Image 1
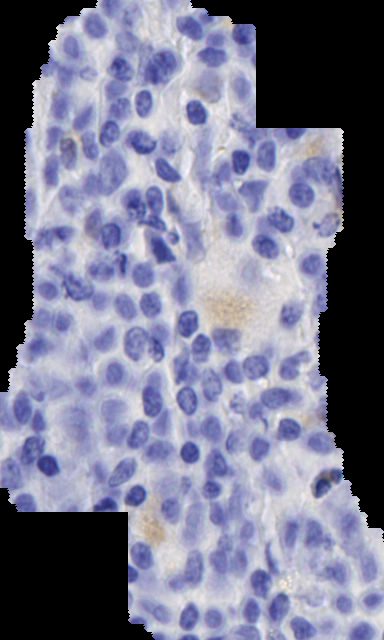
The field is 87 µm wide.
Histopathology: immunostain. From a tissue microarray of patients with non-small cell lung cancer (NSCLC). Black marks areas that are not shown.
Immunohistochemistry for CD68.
Predominantly immune cells.
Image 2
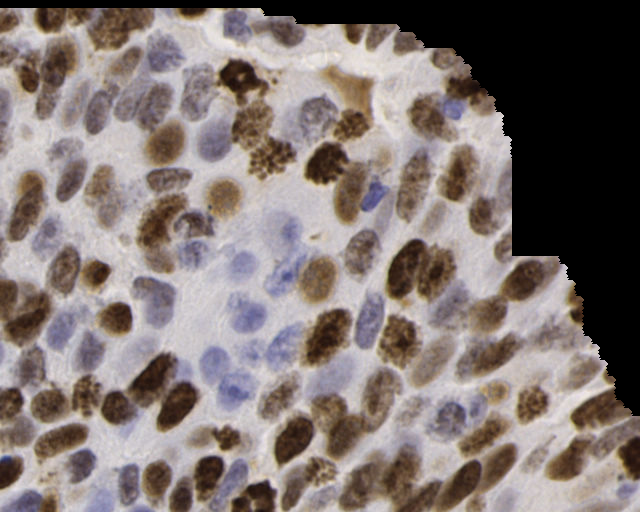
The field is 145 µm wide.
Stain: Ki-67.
This field shows tumor.